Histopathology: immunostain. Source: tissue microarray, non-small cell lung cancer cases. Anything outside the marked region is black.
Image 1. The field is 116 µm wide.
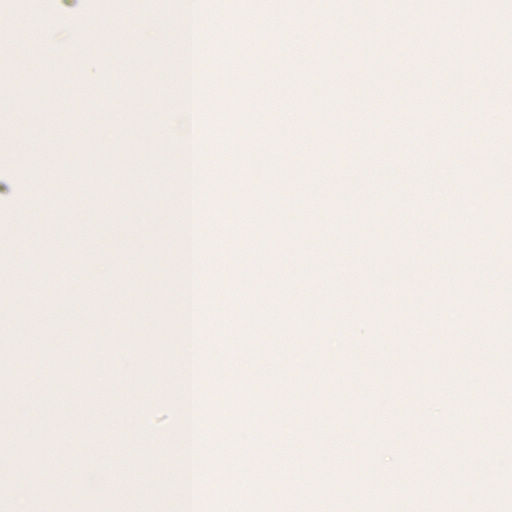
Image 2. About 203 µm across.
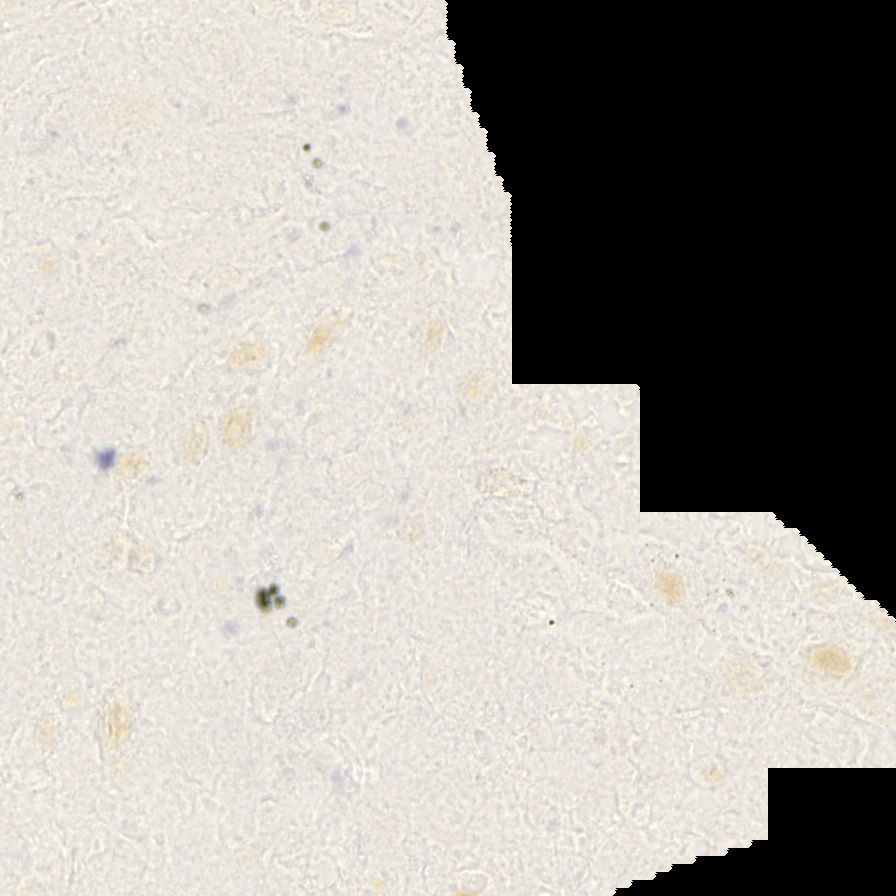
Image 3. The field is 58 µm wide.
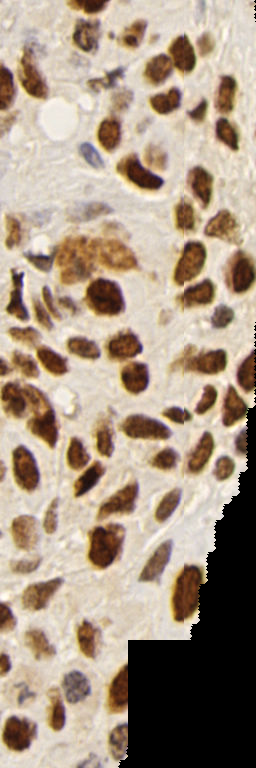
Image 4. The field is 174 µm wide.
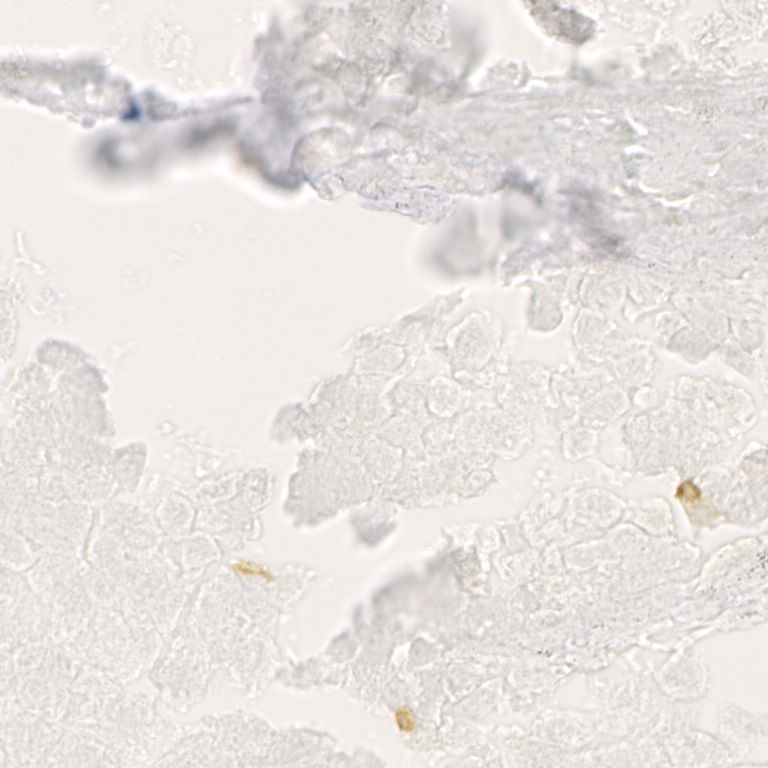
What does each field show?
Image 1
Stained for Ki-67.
Background.
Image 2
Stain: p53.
Necrotic tissue.
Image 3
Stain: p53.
Tumor tissue.
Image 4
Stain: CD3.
Necrotic tissue.